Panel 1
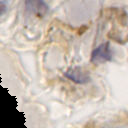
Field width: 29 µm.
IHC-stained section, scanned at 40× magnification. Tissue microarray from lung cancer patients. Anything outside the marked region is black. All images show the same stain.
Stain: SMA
Tissue: alveoli
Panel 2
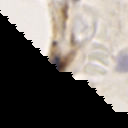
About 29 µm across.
Tissue: alveoli
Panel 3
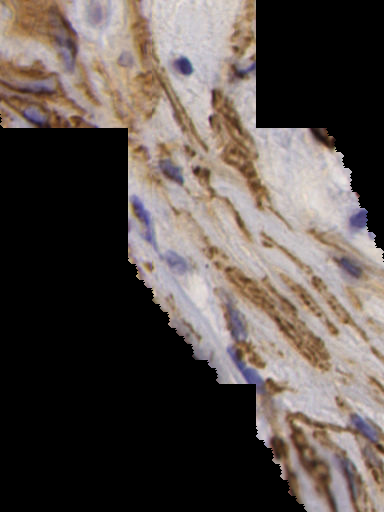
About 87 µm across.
Tissue: stroma